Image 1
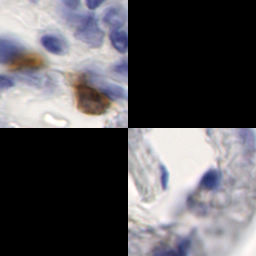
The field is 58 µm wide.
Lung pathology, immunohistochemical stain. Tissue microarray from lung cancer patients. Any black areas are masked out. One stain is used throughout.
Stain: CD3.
Tissue type: alveolar tissue.
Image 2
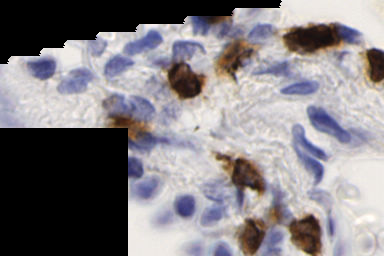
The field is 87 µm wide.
This field shows alveolar tissue.